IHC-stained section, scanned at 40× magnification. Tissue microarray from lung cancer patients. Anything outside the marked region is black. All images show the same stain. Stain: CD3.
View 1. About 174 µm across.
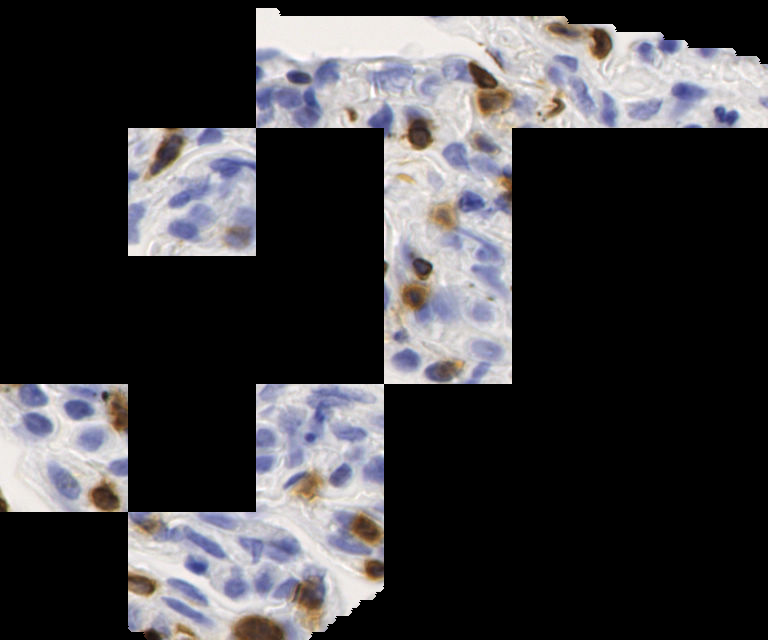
Predominantly alveoli.
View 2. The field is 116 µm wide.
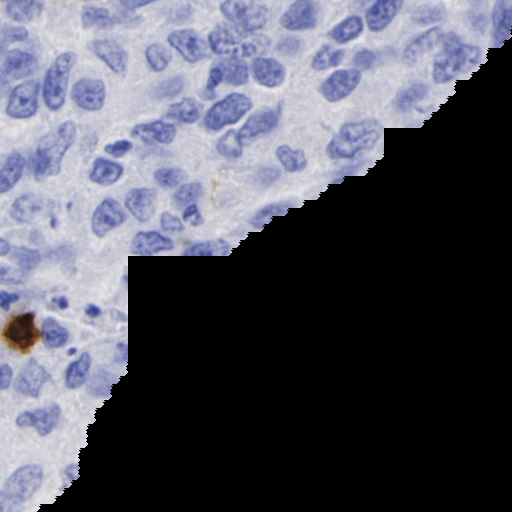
Tissue type: tumor cells.
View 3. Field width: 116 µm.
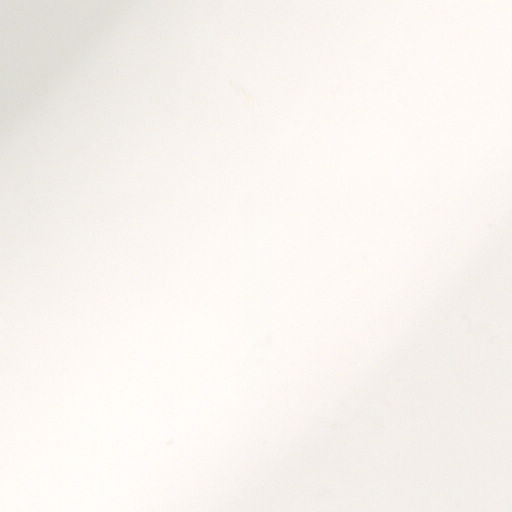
Background.
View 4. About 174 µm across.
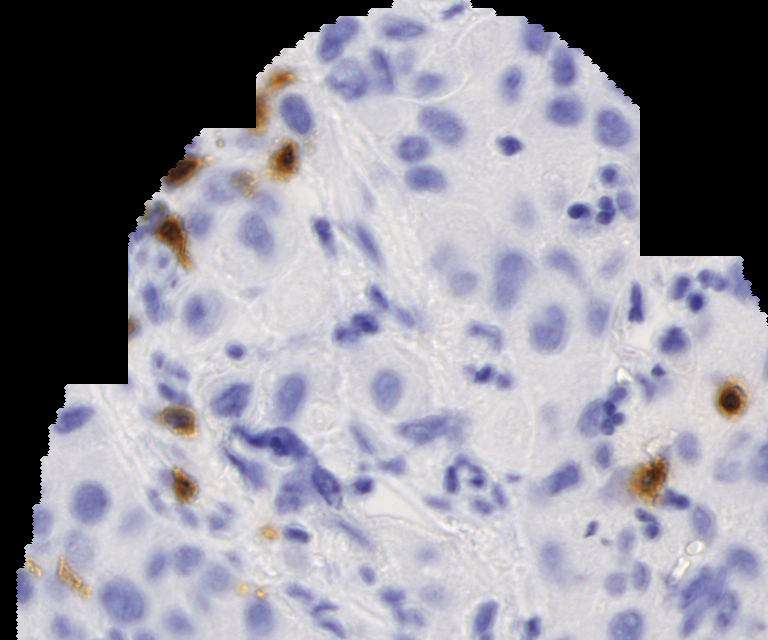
The region was marked as tumor cells.